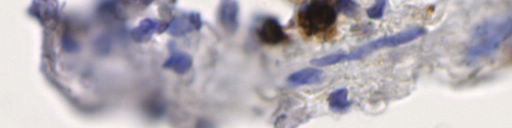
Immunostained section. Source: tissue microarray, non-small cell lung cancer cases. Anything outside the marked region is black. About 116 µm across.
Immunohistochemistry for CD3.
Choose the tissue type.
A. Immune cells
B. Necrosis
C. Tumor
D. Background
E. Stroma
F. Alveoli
F. Alveoli